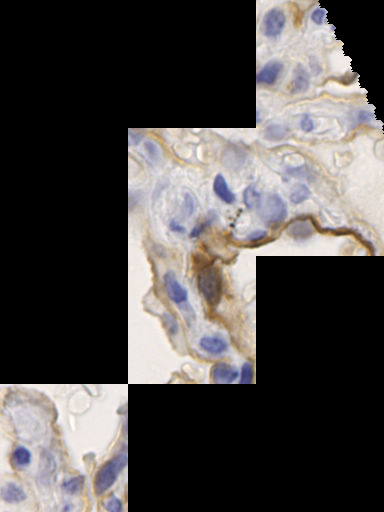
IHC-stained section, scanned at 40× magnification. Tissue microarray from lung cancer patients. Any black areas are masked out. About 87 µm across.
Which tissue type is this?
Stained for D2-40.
Alveolar tissue.